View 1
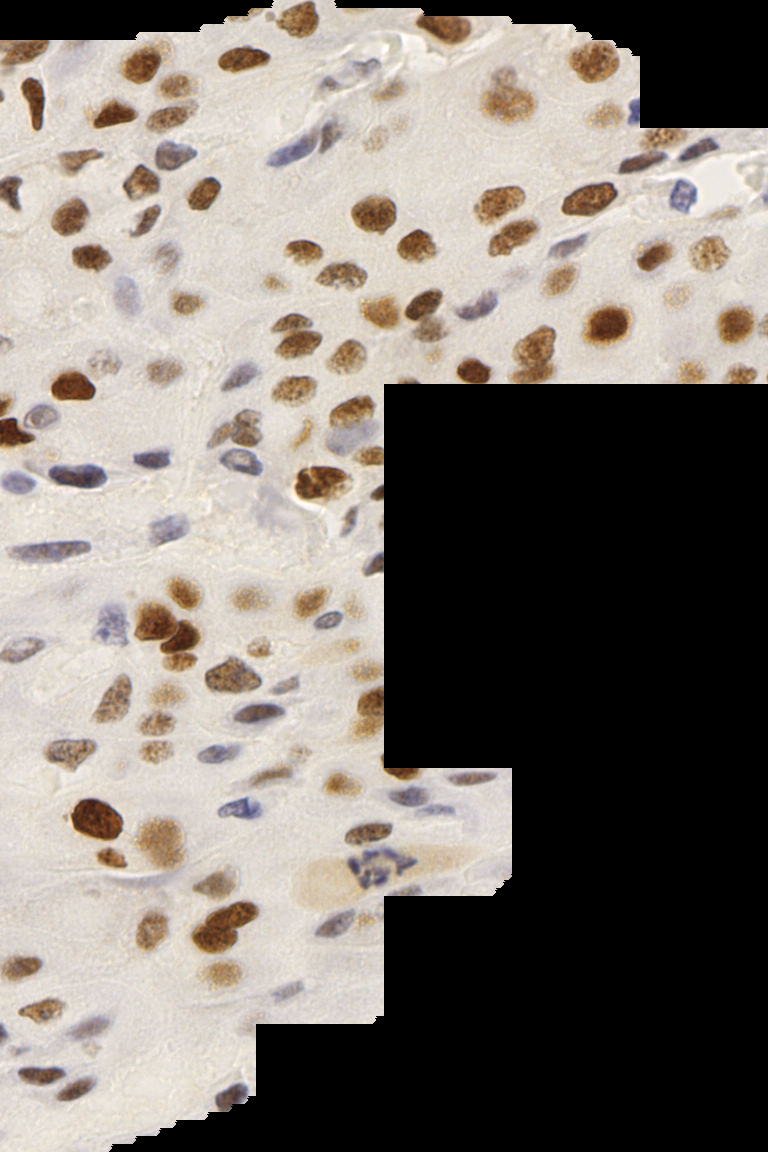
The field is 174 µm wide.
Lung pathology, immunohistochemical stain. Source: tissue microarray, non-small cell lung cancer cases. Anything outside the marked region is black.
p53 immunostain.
Tissue type: tumor tissue.
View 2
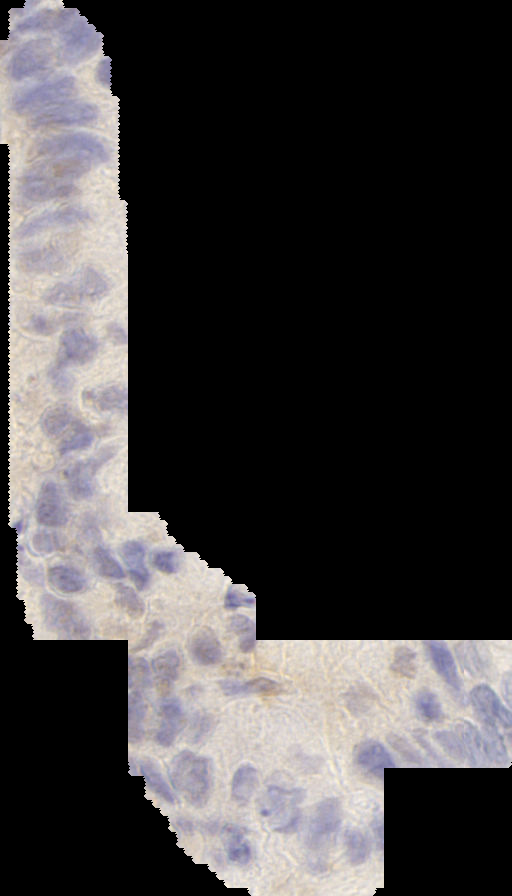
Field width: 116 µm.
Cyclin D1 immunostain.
Tissue type: tumor tissue.
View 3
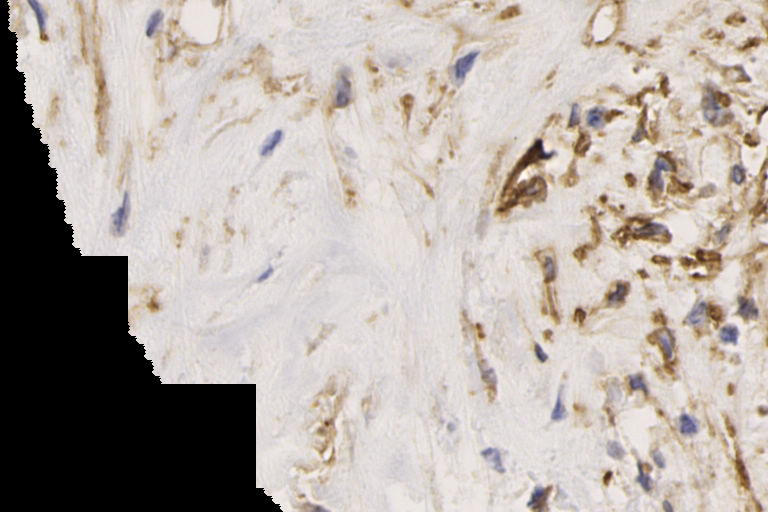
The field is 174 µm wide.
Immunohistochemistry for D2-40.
This field shows stroma.